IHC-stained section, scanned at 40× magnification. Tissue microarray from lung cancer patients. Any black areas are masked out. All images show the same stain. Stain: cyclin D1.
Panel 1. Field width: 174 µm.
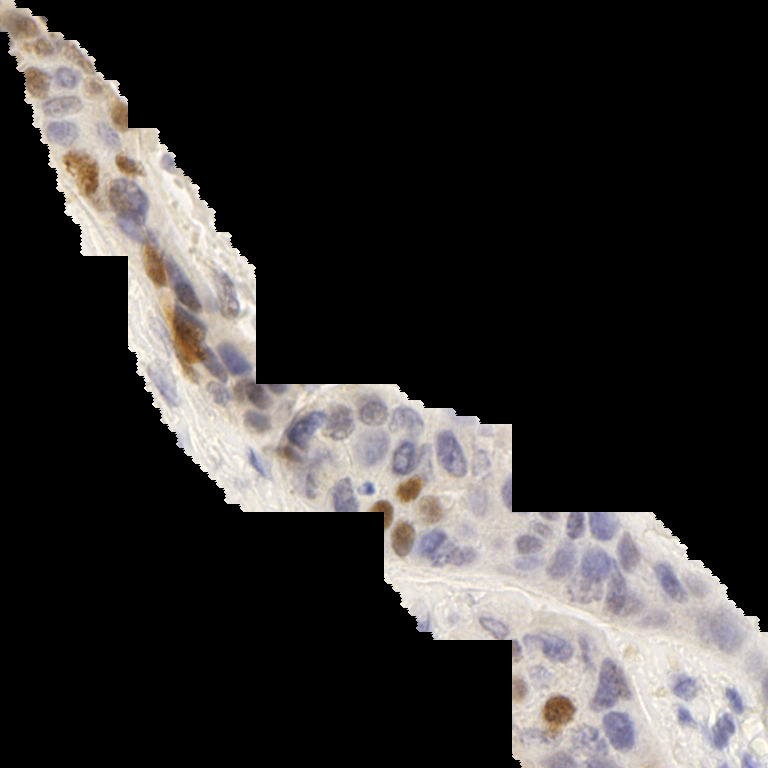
The region was marked as tumor cells.
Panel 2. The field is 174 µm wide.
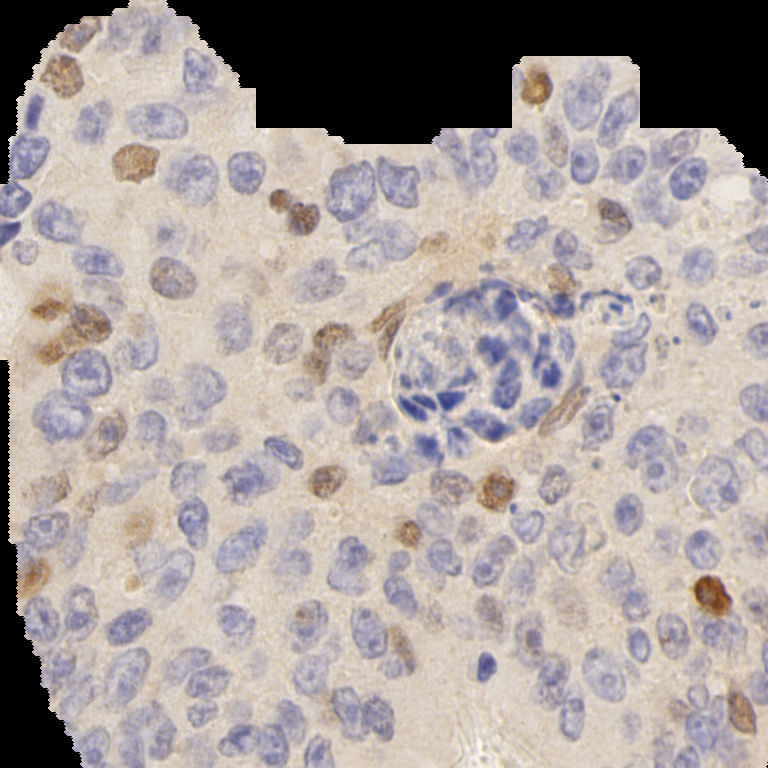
The region was marked as tumor cells.